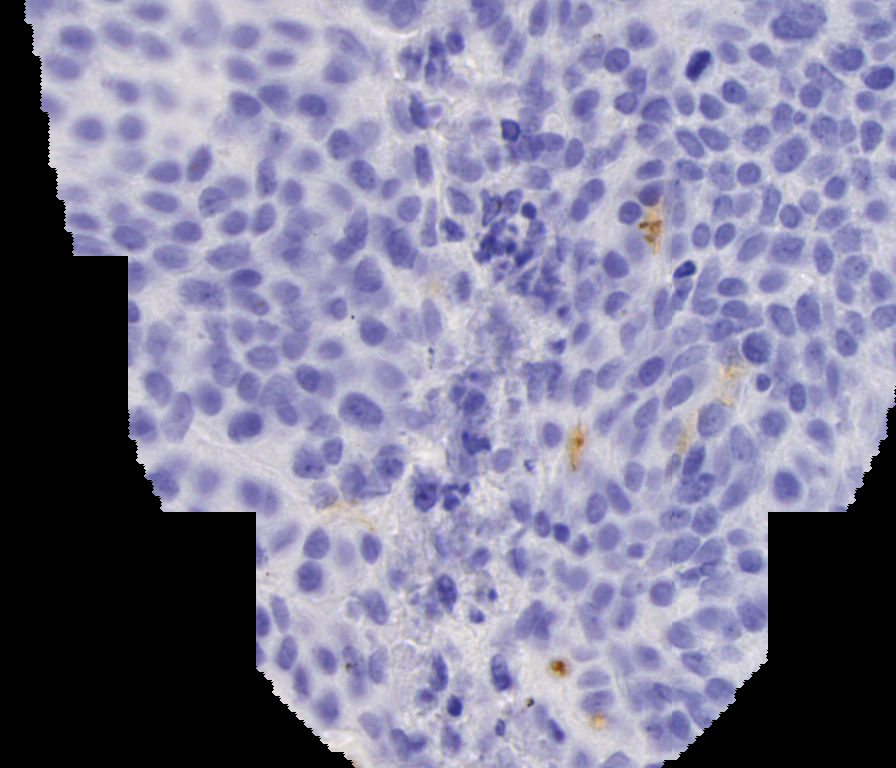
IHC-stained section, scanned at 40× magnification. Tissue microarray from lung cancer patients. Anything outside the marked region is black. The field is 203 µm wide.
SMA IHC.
Predominantly tumor cells.